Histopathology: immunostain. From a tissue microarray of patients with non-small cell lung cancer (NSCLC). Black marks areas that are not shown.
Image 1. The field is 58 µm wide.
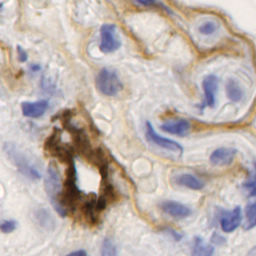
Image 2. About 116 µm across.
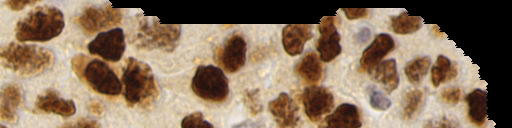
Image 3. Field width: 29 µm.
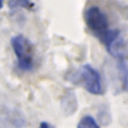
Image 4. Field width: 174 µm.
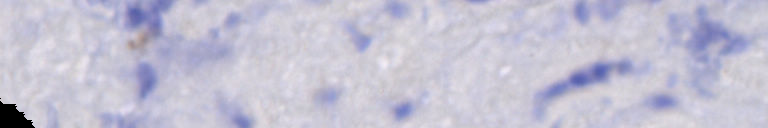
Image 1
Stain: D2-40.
This field shows alveoli.
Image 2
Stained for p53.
The region was marked as tumor tissue.
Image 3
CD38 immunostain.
Tissue type: alveoli.
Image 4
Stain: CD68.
Necrosis.